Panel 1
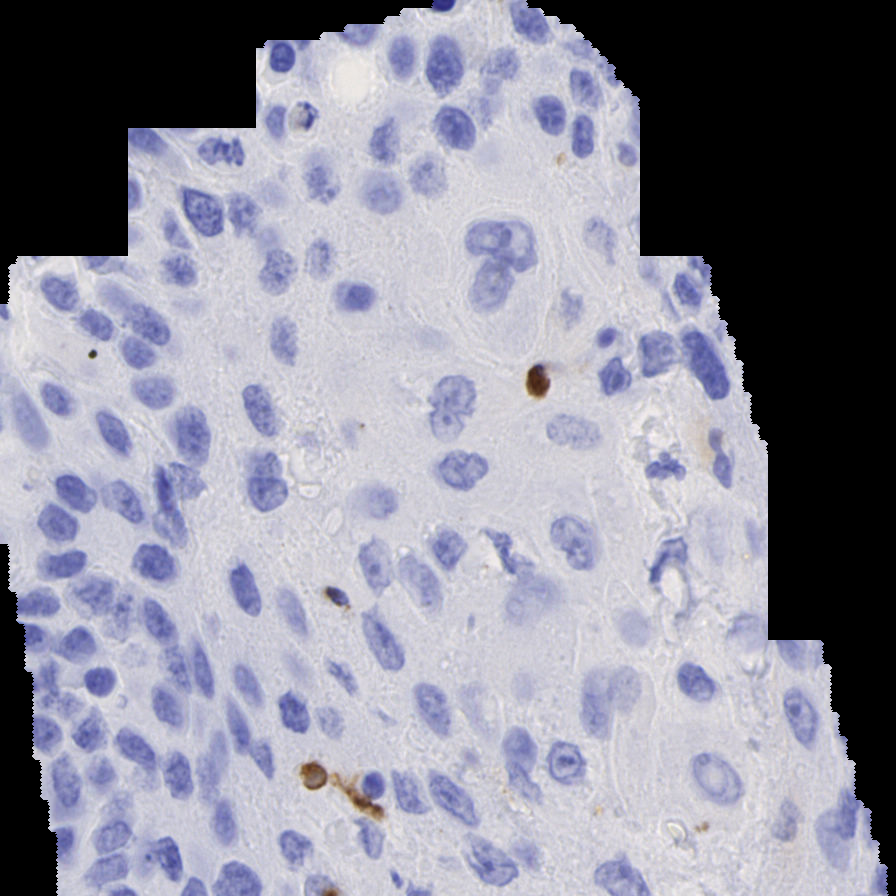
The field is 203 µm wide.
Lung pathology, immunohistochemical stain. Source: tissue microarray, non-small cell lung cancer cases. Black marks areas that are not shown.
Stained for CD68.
Tumor.
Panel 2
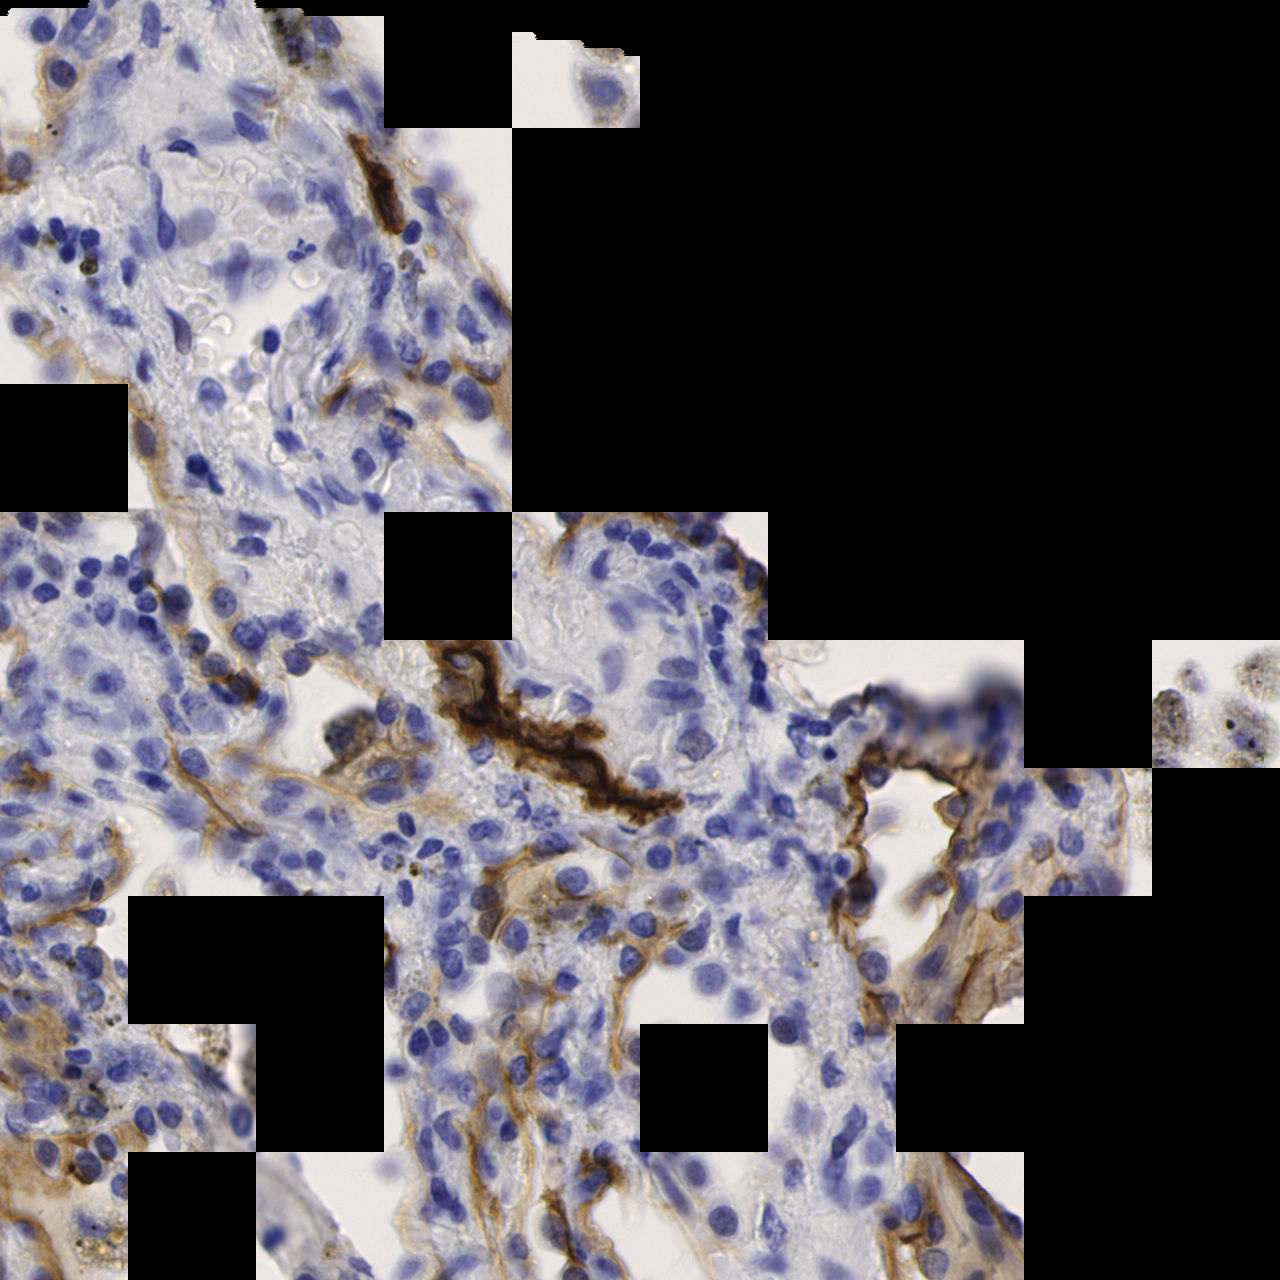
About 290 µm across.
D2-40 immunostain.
The region was marked as alveoli.